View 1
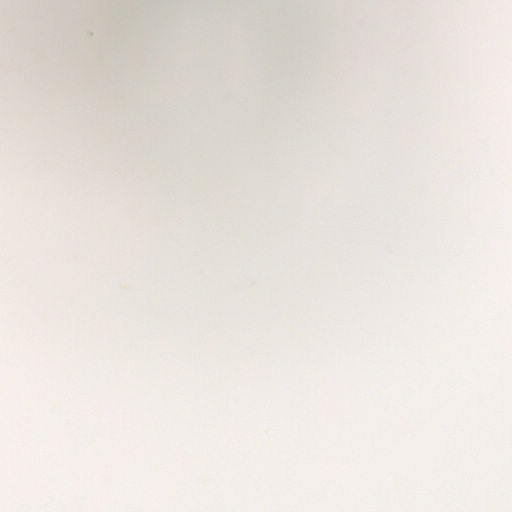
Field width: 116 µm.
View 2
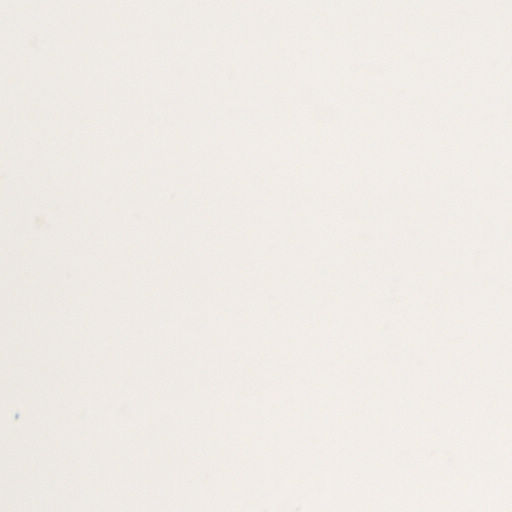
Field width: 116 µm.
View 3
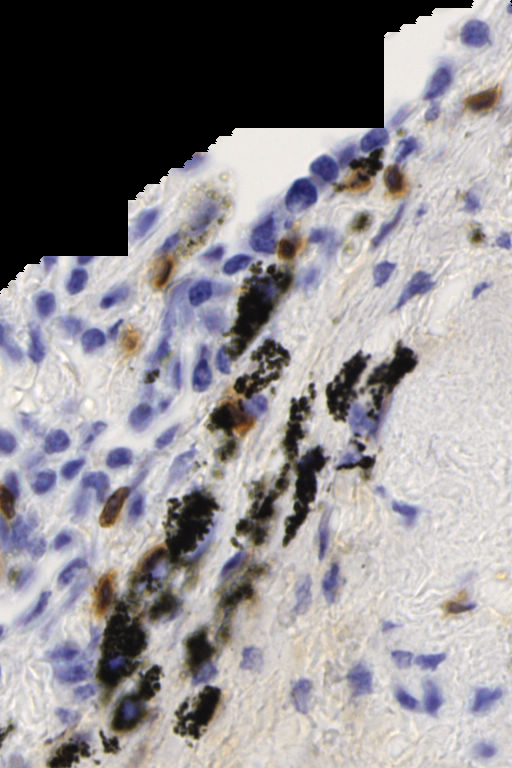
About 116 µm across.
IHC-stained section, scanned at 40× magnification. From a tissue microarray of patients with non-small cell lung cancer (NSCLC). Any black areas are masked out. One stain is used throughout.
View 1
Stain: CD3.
{"tissue": "background"}
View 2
{"tissue": "background"}
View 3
{"tissue": "immune cells"}